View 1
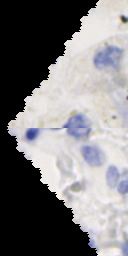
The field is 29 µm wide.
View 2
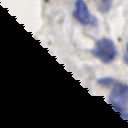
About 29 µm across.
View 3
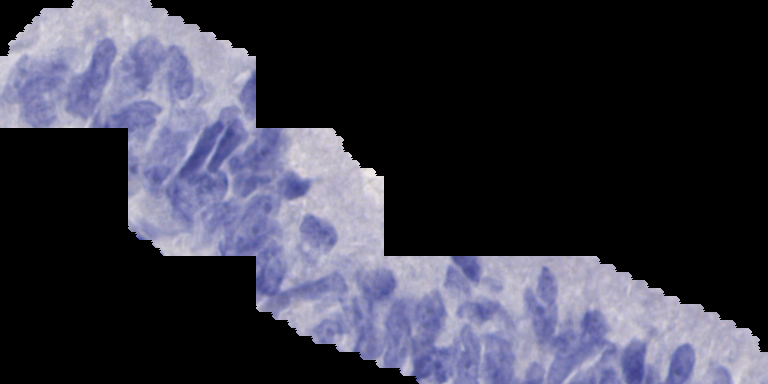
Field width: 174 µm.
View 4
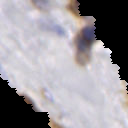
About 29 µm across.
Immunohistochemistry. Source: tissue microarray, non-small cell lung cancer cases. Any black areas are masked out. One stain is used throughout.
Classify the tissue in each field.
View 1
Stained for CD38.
Alveolar tissue.
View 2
Alveolar tissue.
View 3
Tumor cells.
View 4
Stromal tissue.